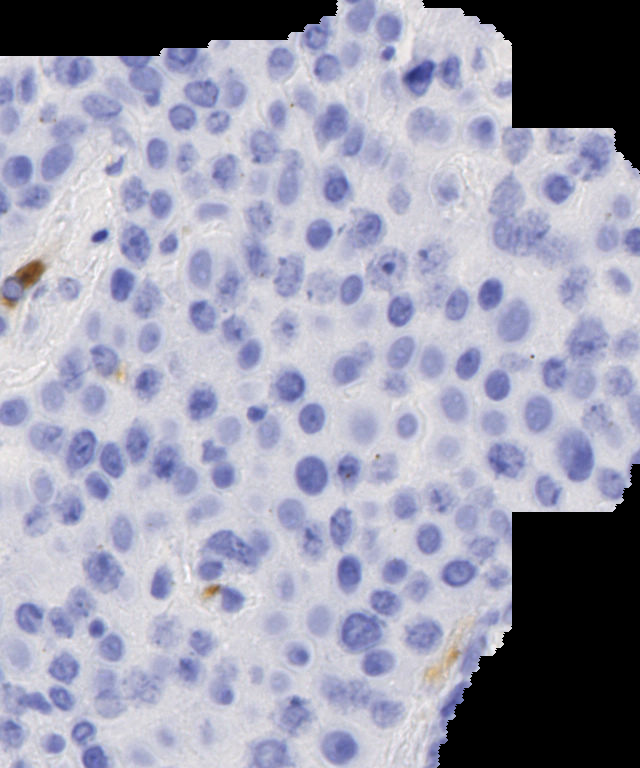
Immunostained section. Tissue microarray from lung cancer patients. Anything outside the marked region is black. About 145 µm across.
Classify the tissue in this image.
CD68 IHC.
Tumor.